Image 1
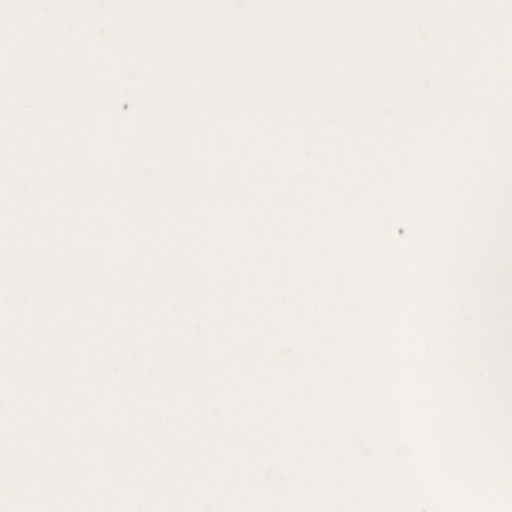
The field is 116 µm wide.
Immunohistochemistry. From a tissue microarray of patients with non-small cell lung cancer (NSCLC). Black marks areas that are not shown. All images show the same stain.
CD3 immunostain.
{"tissue": "background"}
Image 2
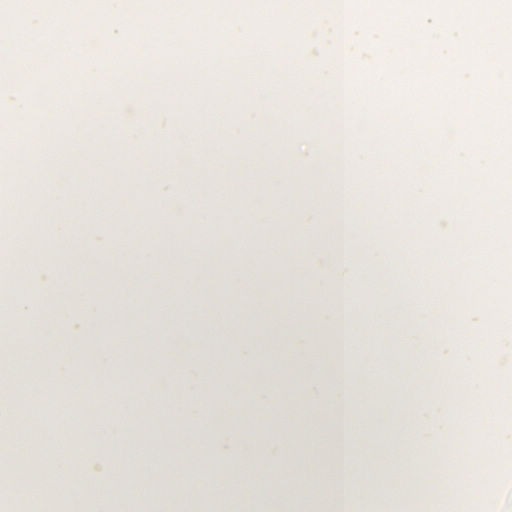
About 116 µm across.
{"tissue": "background"}
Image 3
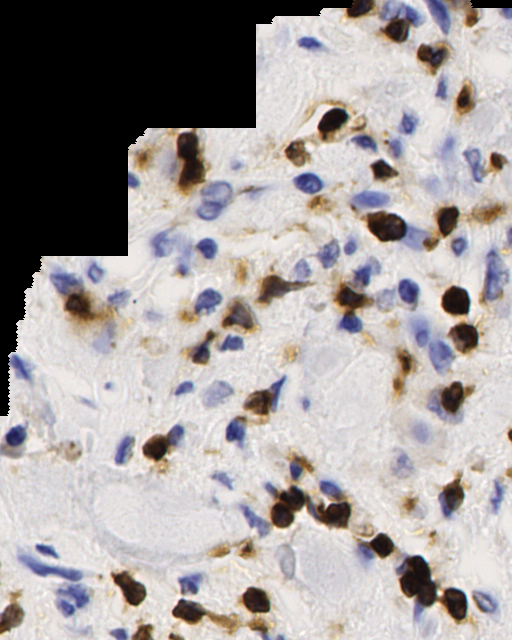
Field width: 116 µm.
{"tissue": "stroma"}